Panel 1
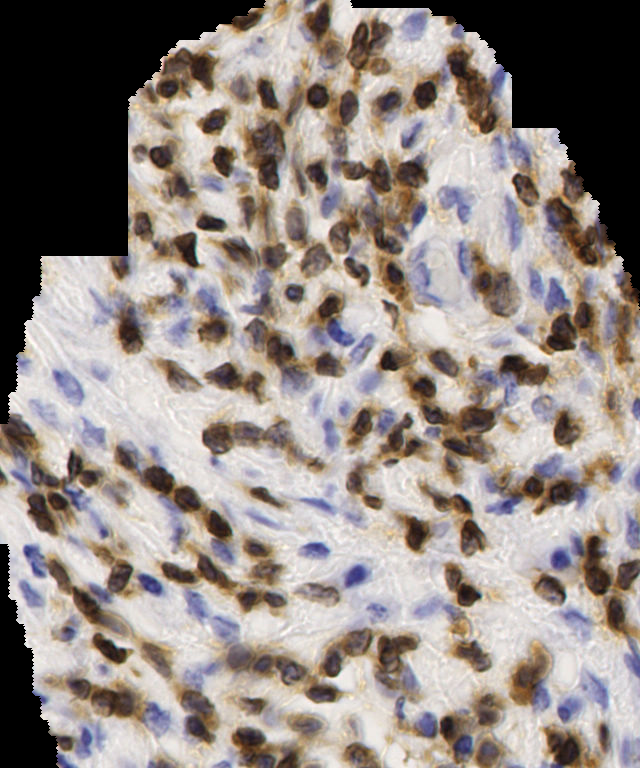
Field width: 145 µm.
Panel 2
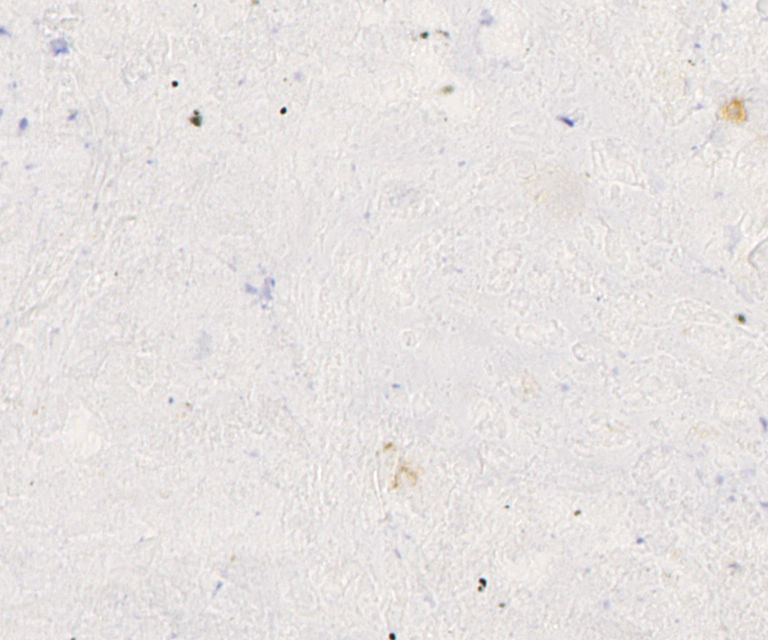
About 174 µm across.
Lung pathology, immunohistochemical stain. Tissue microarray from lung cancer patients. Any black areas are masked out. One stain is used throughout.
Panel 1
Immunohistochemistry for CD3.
{"tissue": "immune cells"}
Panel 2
{"tissue": "necrosis"}